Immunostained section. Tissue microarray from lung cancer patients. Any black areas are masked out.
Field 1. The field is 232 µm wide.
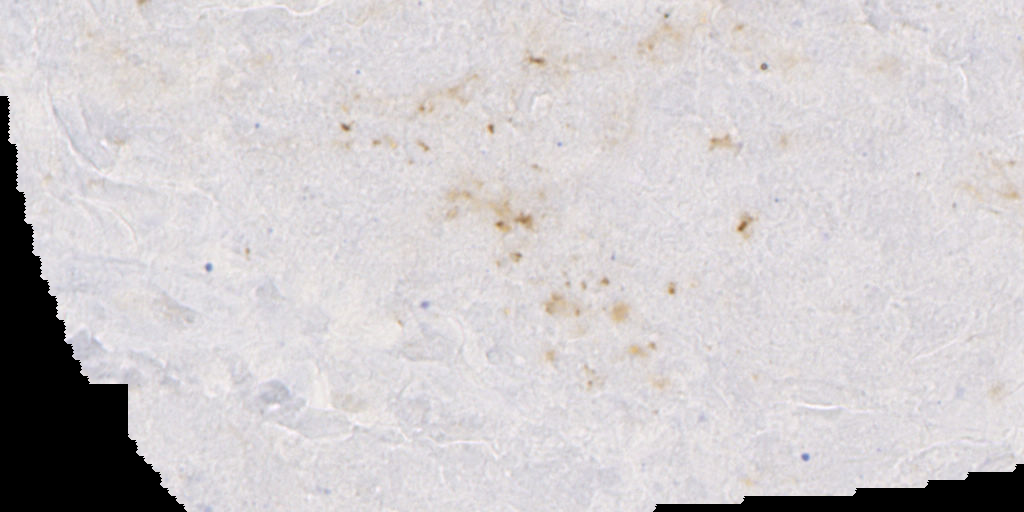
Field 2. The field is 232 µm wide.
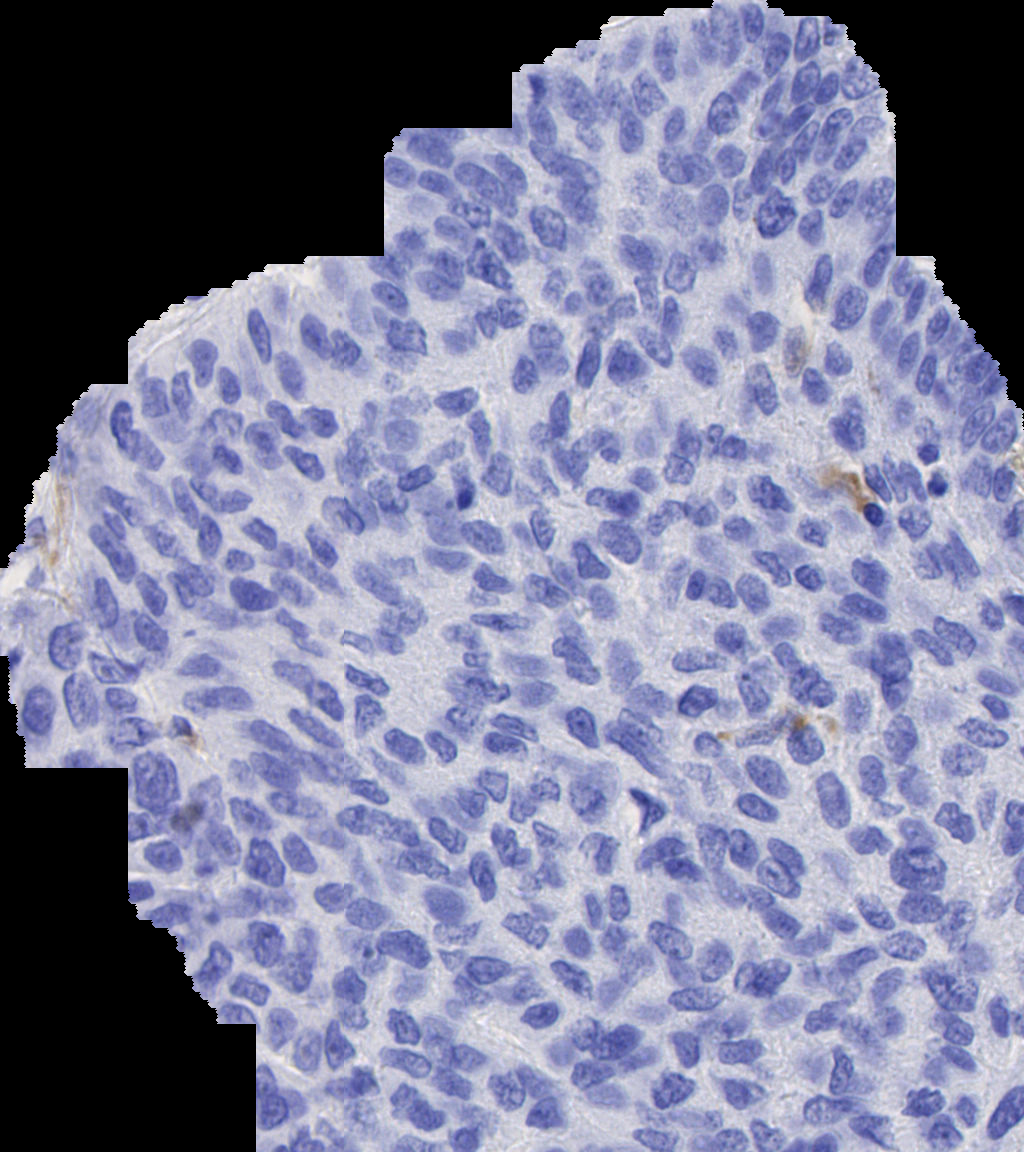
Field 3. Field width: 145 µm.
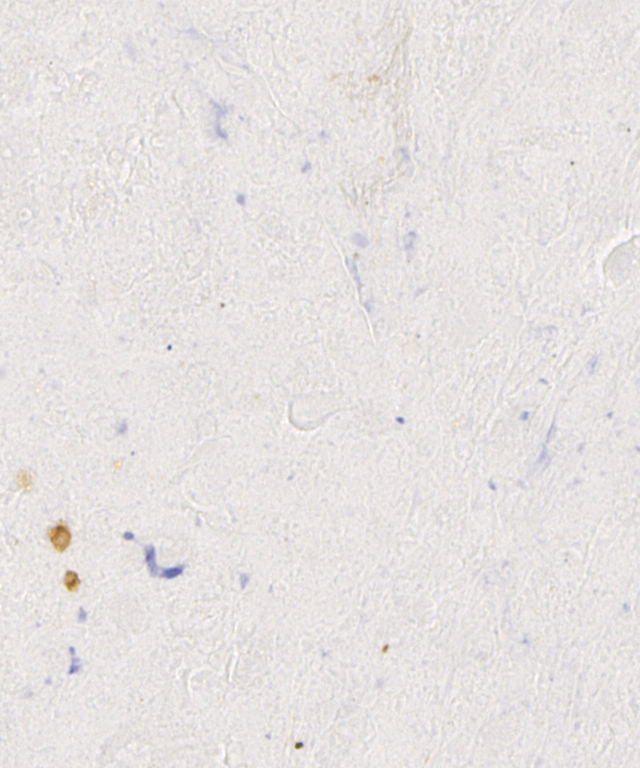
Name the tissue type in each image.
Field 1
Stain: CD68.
Necrosis.
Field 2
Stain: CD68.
Tumor tissue.
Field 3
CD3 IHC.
Necrosis.